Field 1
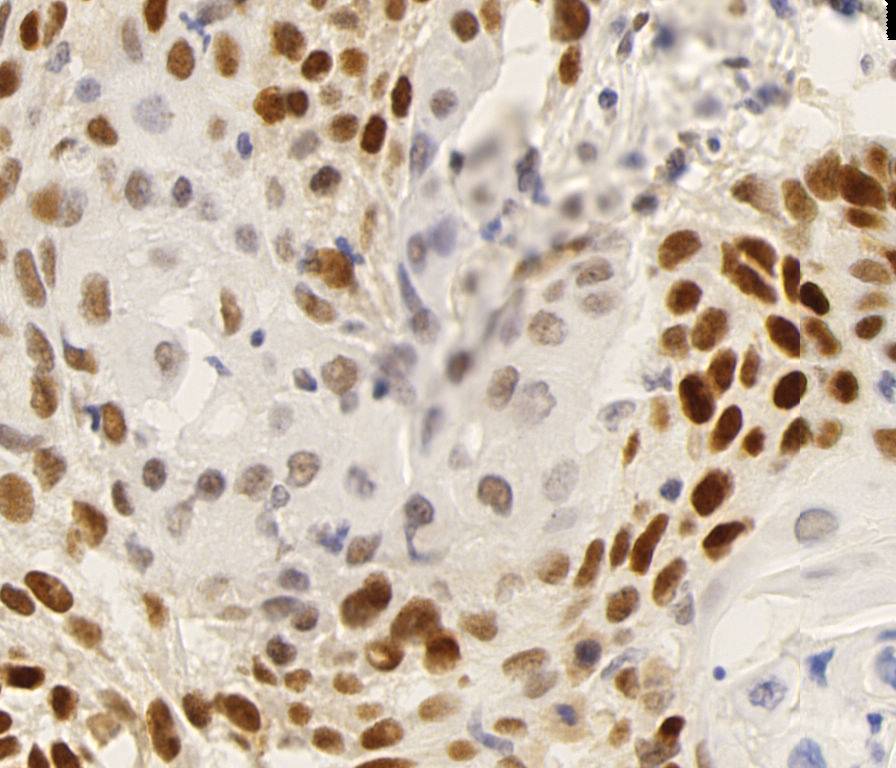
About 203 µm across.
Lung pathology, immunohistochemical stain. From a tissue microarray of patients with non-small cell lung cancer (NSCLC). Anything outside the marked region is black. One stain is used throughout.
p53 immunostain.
This field shows tumor cells.
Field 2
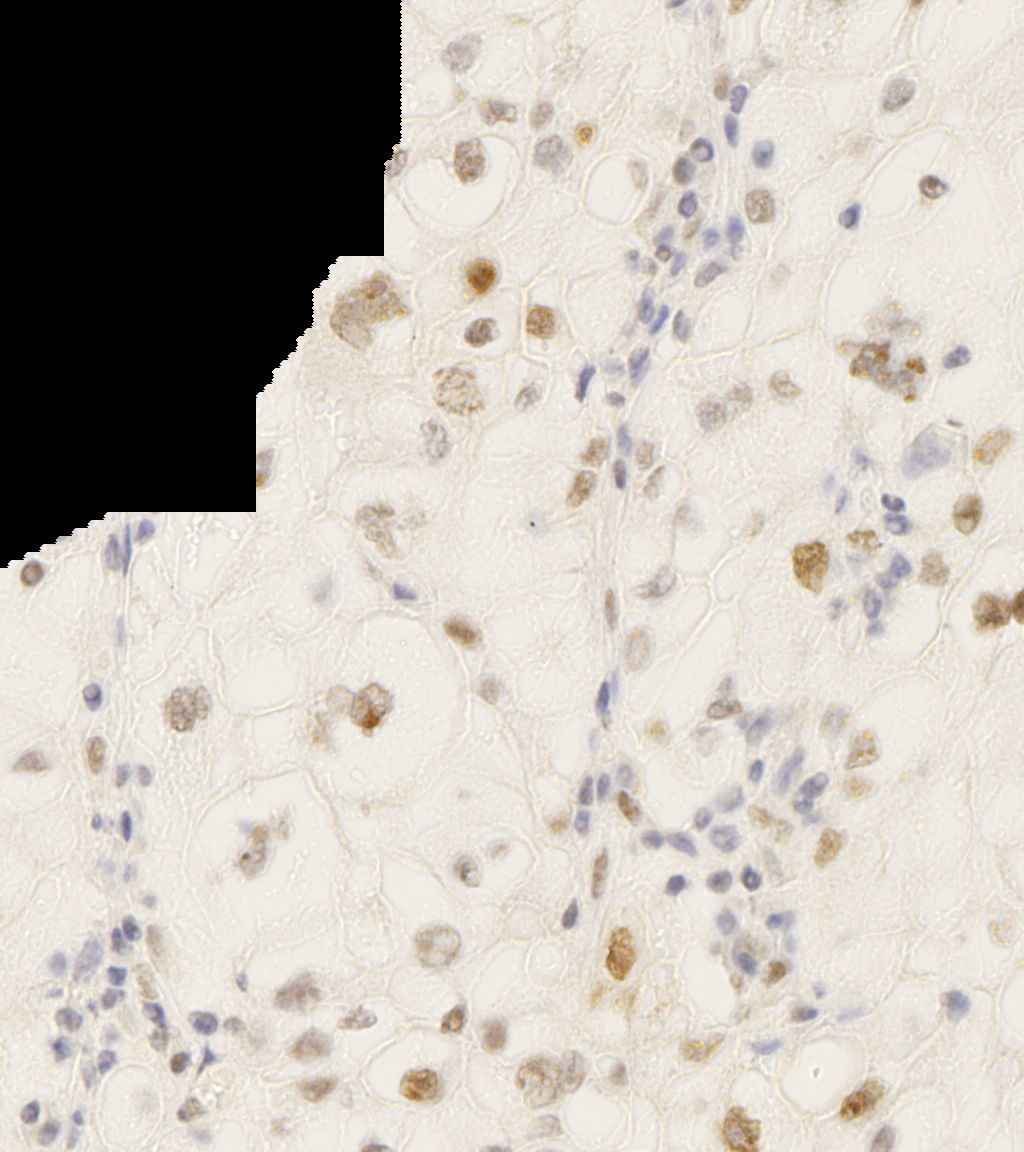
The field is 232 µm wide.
Tissue type: tumor cells.